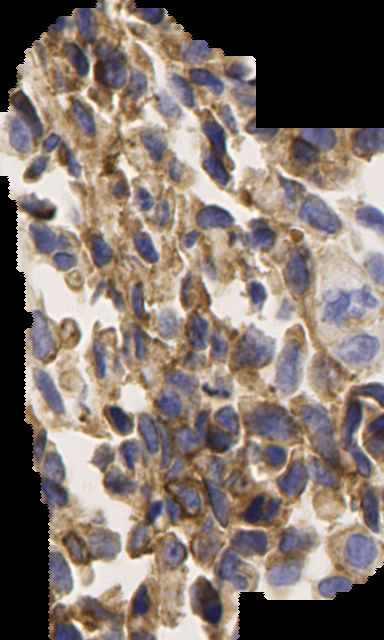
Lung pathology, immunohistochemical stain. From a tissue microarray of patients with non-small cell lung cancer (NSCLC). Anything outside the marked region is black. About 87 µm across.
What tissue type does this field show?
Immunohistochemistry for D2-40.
Tumor cells.